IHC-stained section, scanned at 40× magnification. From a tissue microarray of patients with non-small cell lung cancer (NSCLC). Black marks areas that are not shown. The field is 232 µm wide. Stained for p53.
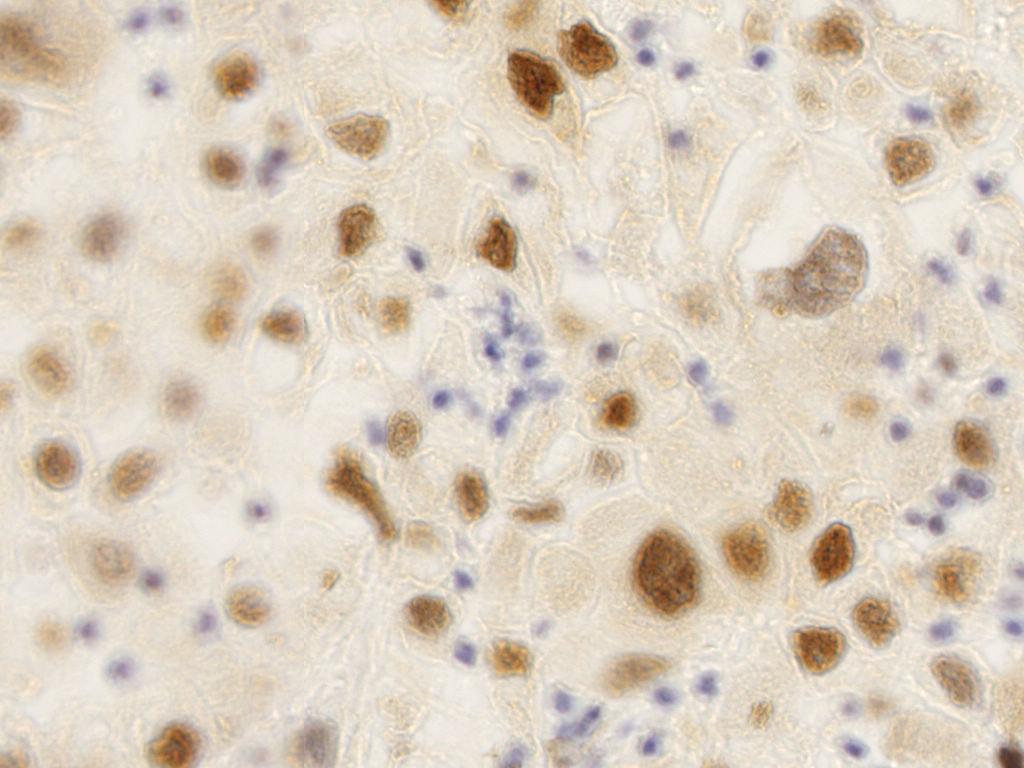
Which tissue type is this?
Tumor.